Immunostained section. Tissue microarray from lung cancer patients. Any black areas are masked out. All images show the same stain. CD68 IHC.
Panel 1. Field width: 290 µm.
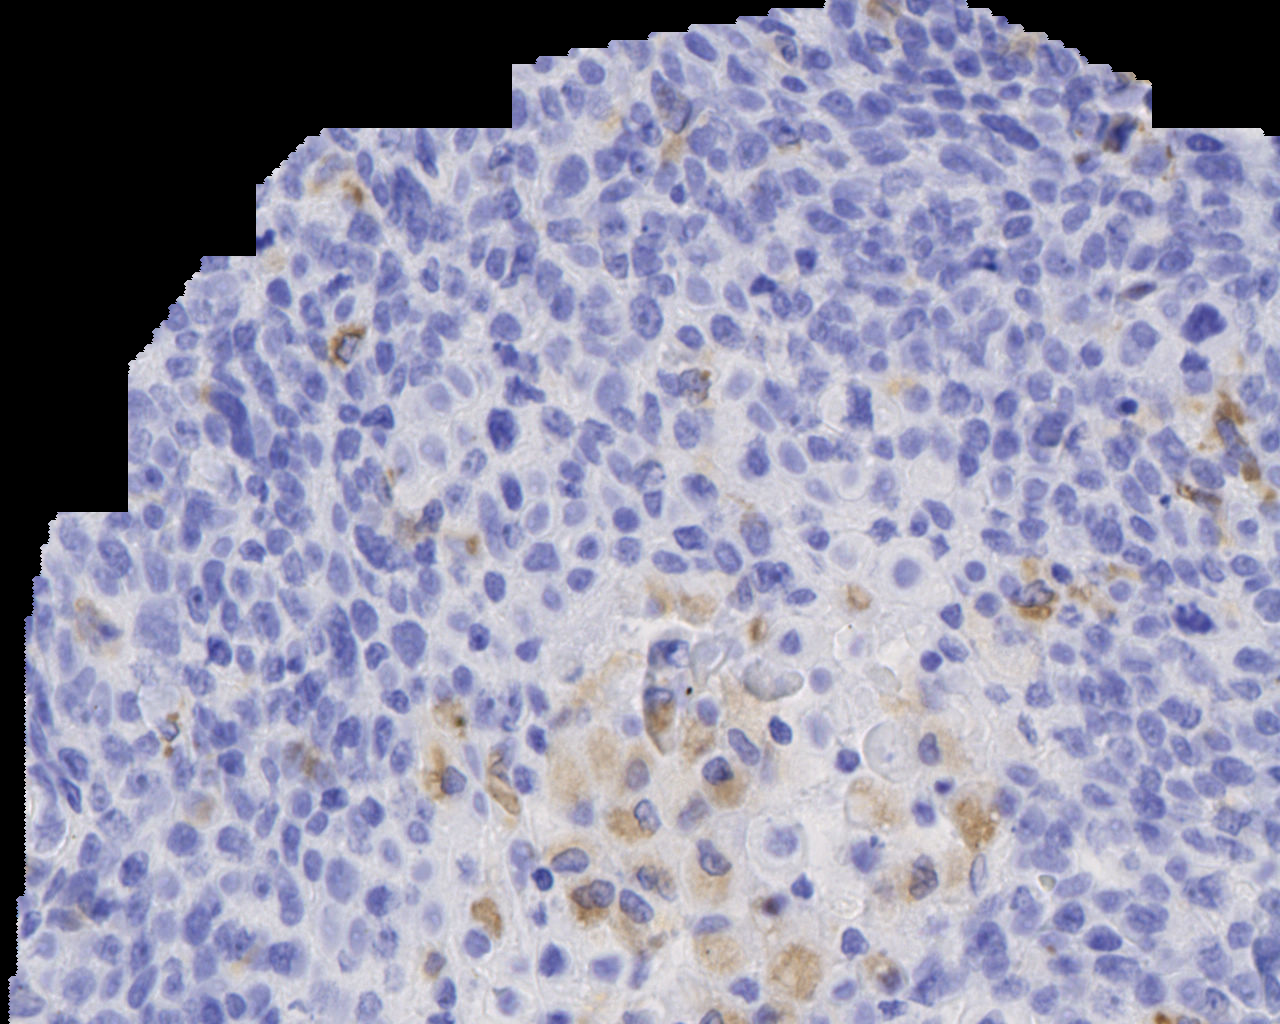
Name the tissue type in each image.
Tumor tissue.
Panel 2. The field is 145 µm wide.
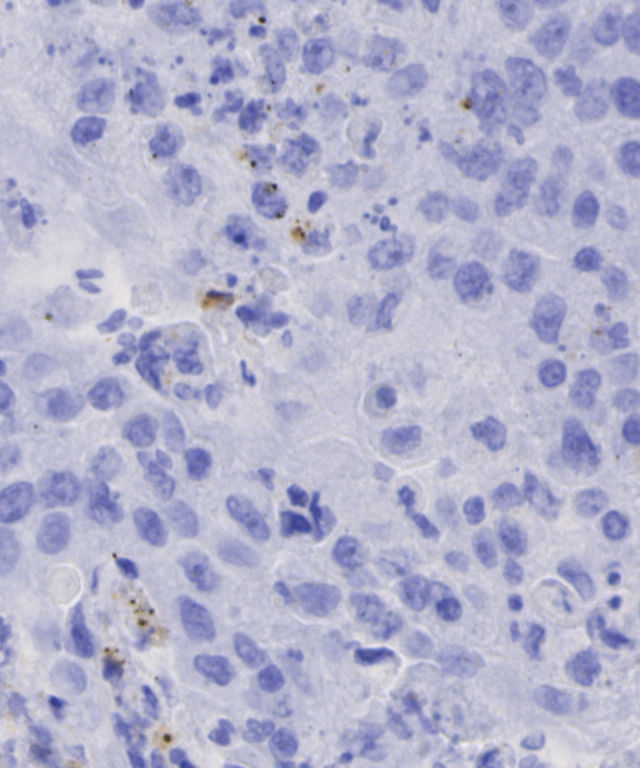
Tumor tissue.